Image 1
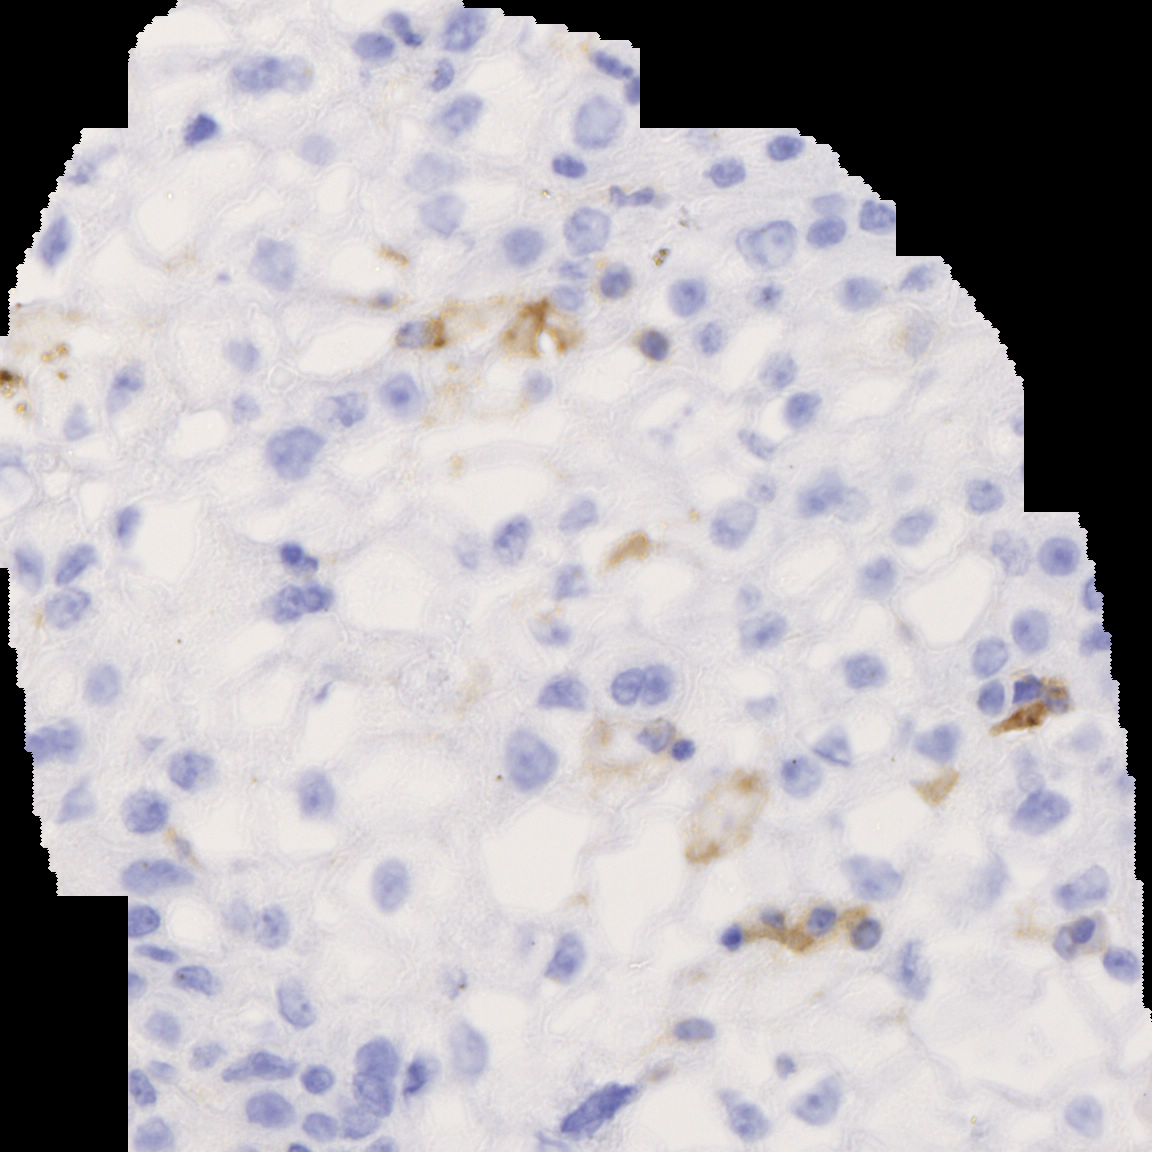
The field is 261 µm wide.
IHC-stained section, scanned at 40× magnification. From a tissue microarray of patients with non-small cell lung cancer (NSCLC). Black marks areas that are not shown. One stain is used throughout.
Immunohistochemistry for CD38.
{"tissue": "tumor"}
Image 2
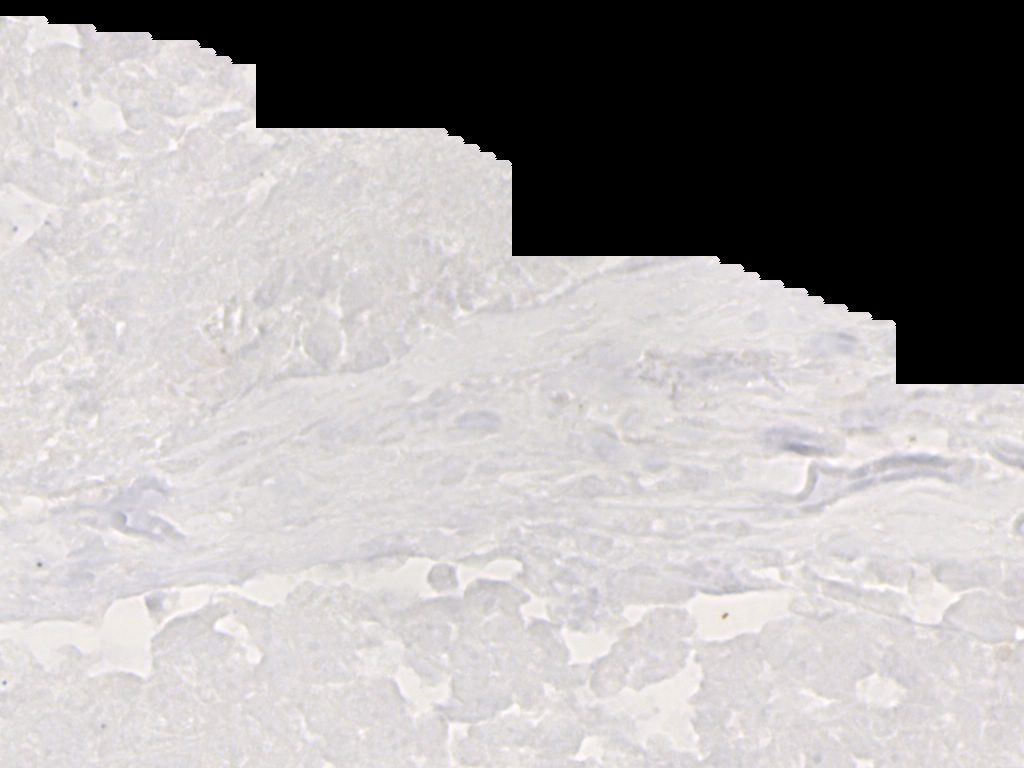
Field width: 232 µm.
{"tissue": "necrosis"}
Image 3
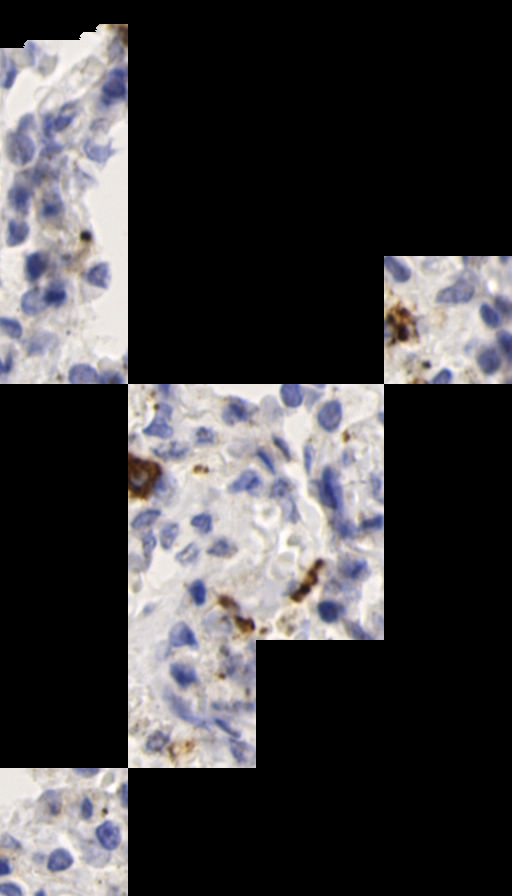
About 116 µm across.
{"tissue": "alveoli"}